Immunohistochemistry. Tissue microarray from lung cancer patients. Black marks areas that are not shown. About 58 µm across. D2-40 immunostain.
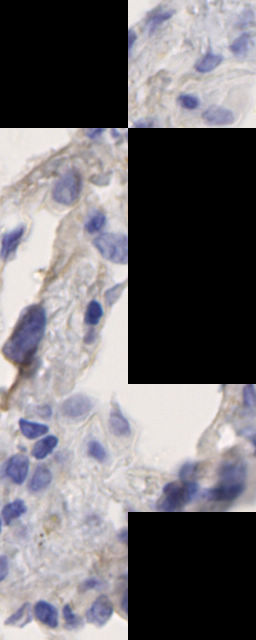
Alveolar tissue.